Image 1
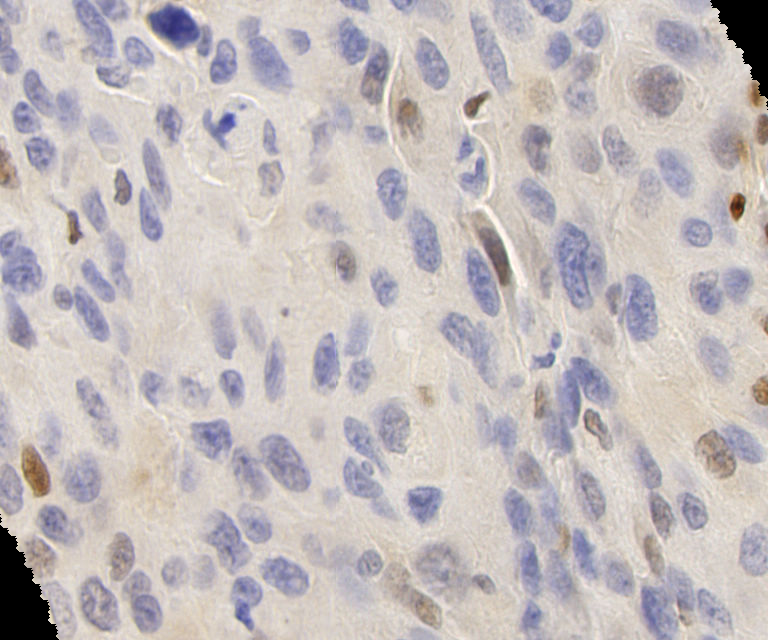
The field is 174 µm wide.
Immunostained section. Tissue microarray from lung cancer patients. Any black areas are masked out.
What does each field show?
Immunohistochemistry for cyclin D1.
Tumor tissue.
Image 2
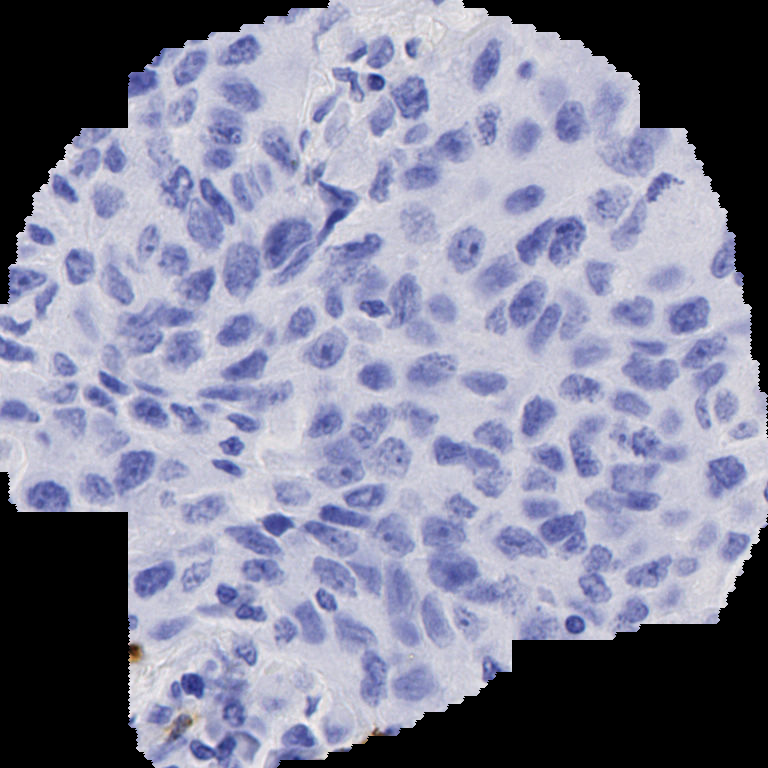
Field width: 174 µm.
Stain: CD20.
Tumor tissue.
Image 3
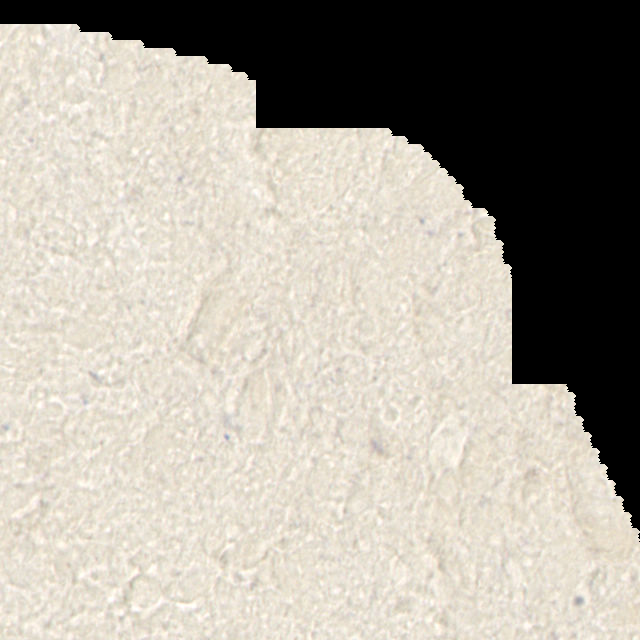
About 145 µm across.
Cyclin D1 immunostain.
Necrosis.
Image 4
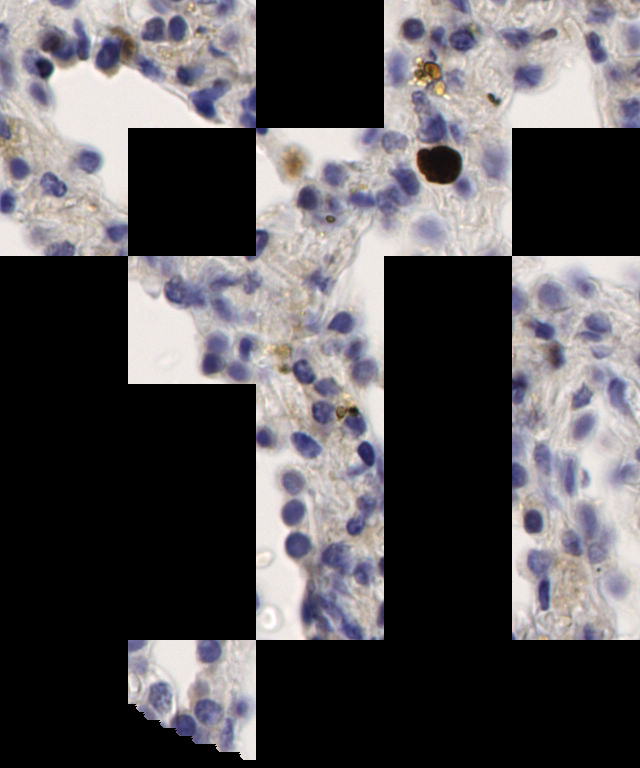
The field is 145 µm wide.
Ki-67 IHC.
Alveoli.